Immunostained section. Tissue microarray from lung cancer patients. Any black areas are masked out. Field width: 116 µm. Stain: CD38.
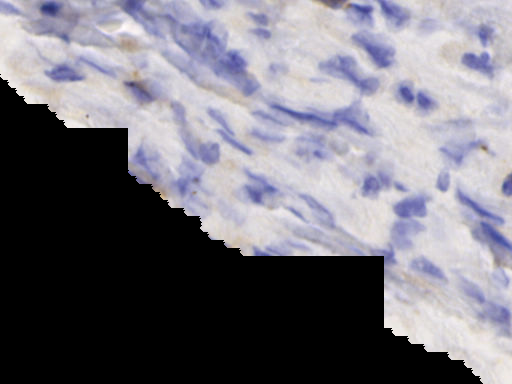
Tissue: stroma